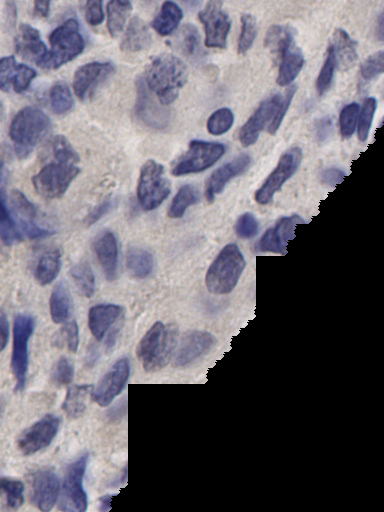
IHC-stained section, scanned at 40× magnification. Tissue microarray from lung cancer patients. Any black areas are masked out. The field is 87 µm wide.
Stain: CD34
Tissue: tumor